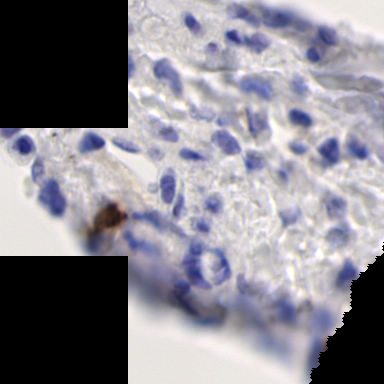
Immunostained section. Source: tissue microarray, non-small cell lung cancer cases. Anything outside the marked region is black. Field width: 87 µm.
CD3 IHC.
This field shows alveolar tissue.